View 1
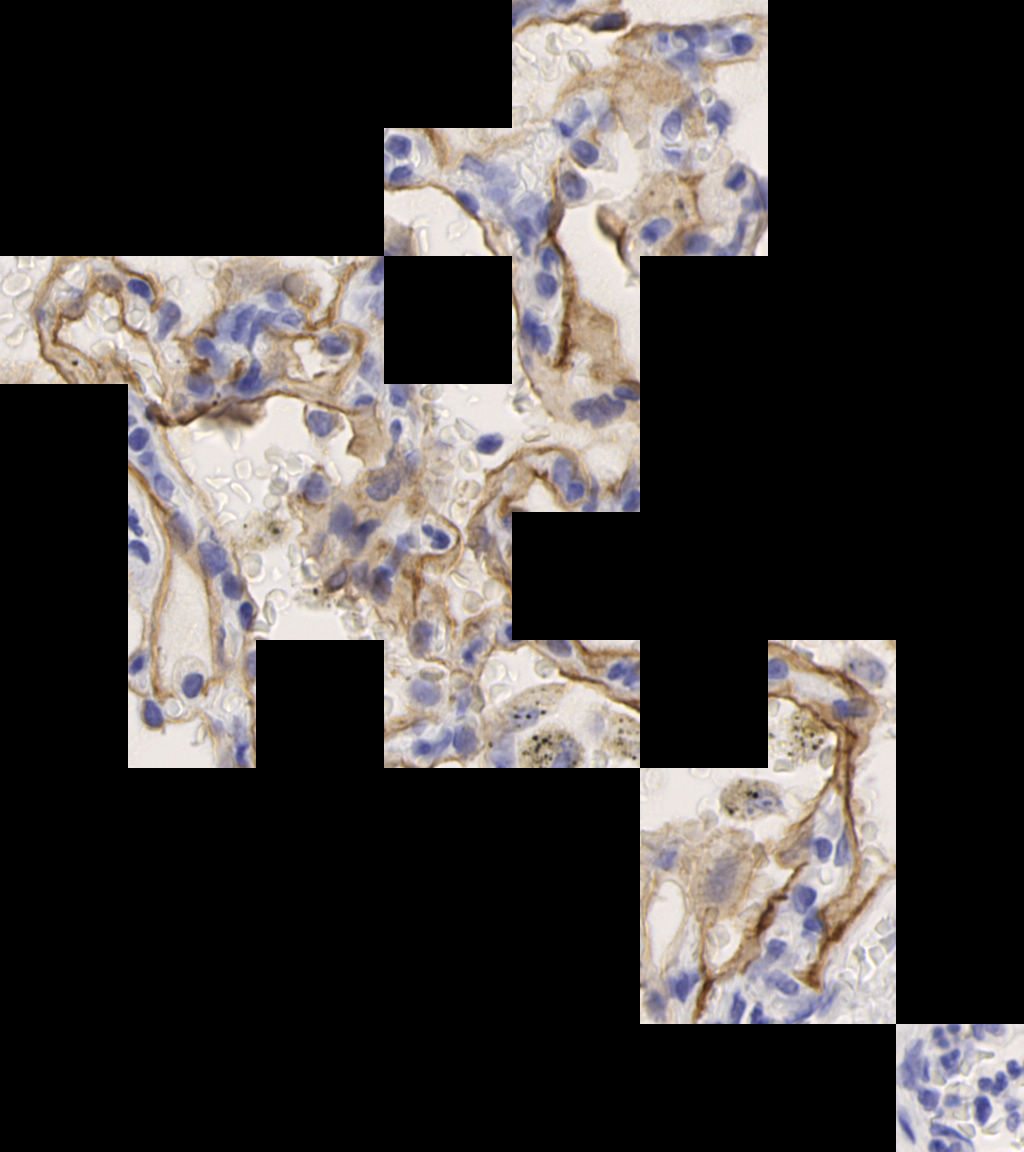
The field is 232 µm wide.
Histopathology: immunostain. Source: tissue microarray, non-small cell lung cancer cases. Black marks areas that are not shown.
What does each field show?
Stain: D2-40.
Alveolar tissue.
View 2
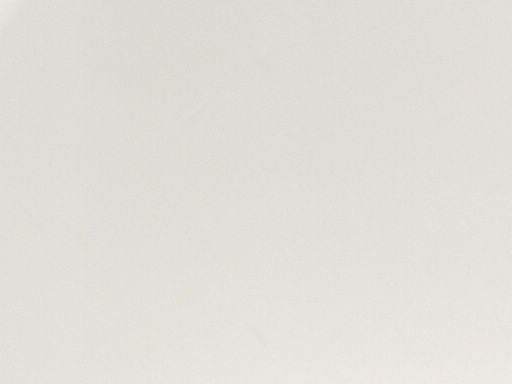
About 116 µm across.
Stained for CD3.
Background.
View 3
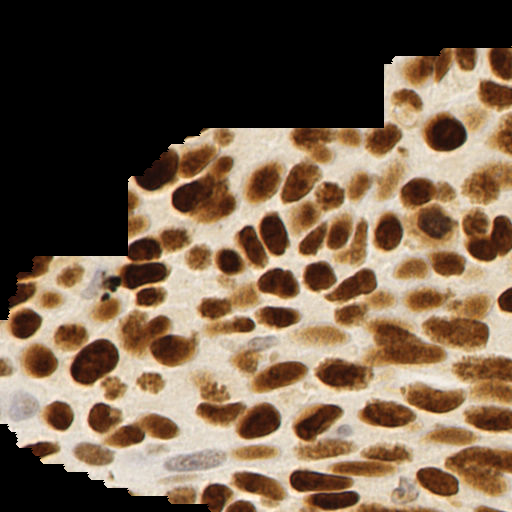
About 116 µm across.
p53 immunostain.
Tumor cells.